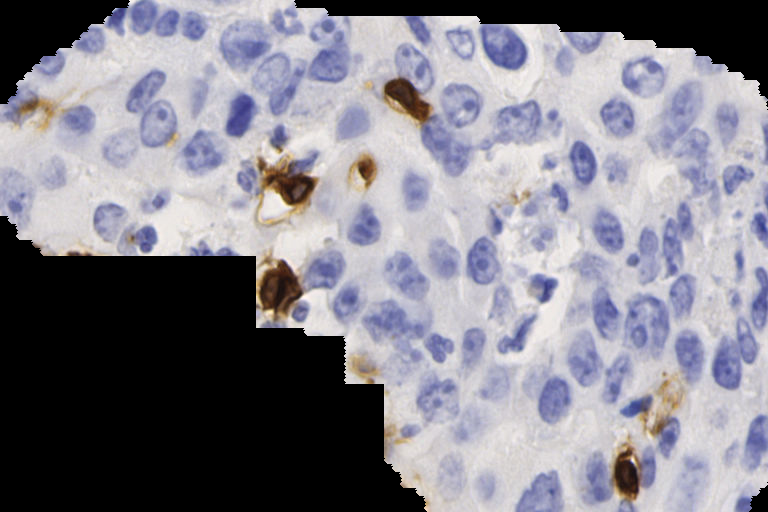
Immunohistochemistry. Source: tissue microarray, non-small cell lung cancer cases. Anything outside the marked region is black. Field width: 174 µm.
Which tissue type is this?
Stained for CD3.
Tumor.